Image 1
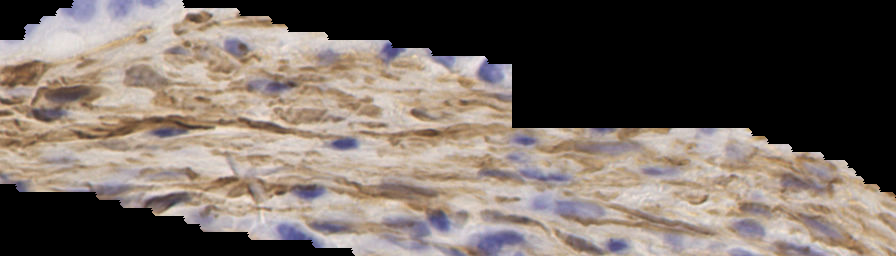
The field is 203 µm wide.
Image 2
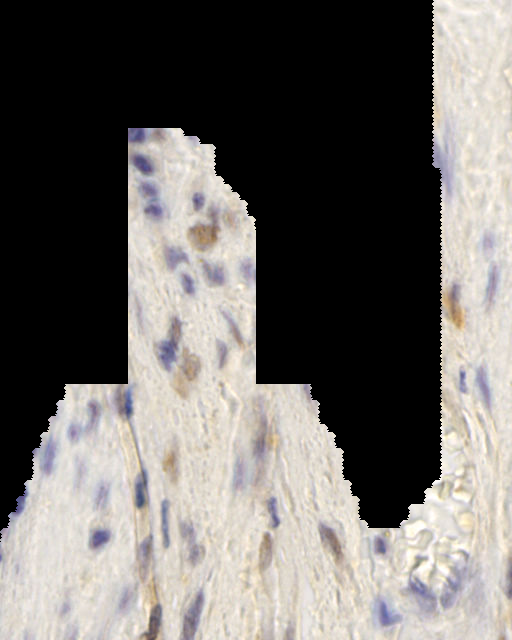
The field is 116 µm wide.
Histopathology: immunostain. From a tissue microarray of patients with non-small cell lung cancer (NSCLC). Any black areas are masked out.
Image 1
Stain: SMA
Tissue: stroma
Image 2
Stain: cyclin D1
Tissue: stroma